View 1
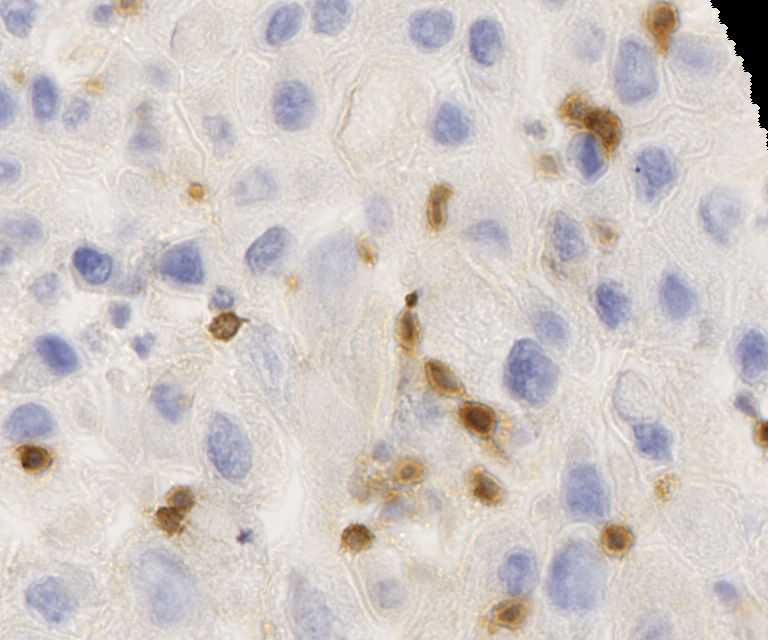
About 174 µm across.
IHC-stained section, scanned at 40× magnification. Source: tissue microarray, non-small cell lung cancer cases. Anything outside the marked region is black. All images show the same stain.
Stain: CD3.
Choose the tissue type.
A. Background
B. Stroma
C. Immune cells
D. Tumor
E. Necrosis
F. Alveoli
D. Tumor
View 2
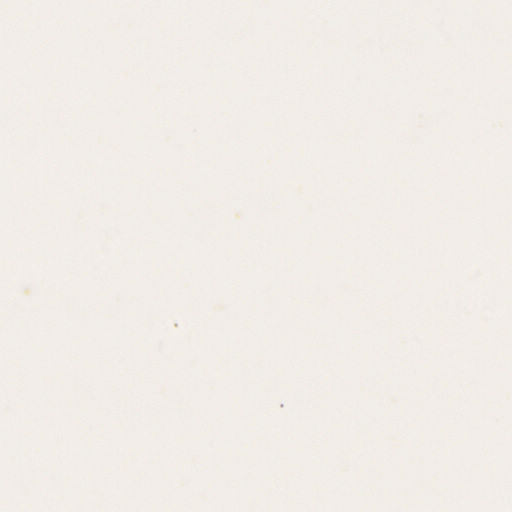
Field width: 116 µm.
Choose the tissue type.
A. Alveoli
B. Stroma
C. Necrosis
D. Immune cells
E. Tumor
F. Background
F. Background